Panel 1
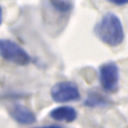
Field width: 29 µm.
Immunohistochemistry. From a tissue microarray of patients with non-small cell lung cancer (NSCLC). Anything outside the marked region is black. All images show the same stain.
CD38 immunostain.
{"tissue": "alveoli"}
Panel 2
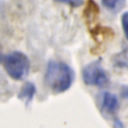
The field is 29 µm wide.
{"tissue": "alveoli"}
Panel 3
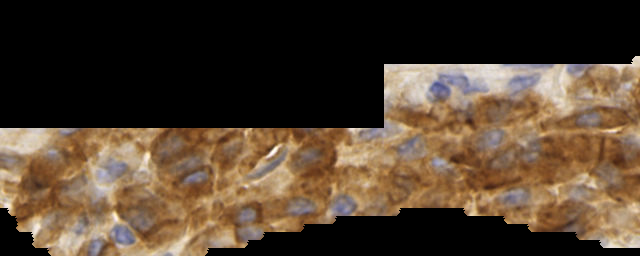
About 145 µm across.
{"tissue": "immune cells"}
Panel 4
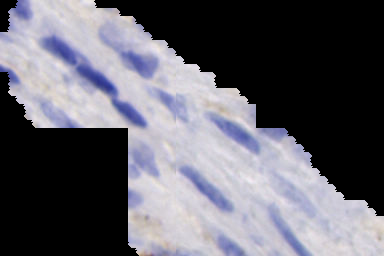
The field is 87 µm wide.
{"tissue": "stroma"}
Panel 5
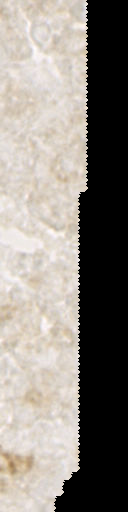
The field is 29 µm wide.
{"tissue": "necrosis"}
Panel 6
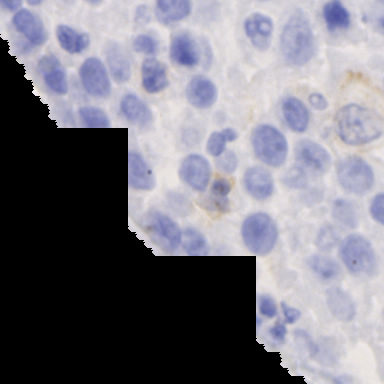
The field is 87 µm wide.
{"tissue": "tumor"}